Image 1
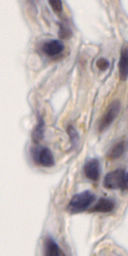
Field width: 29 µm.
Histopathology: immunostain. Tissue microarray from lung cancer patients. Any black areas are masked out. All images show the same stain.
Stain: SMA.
Alveoli.
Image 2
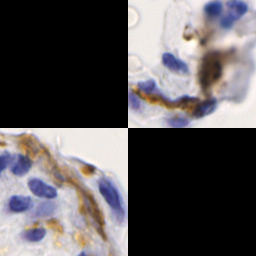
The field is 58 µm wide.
Alveoli.